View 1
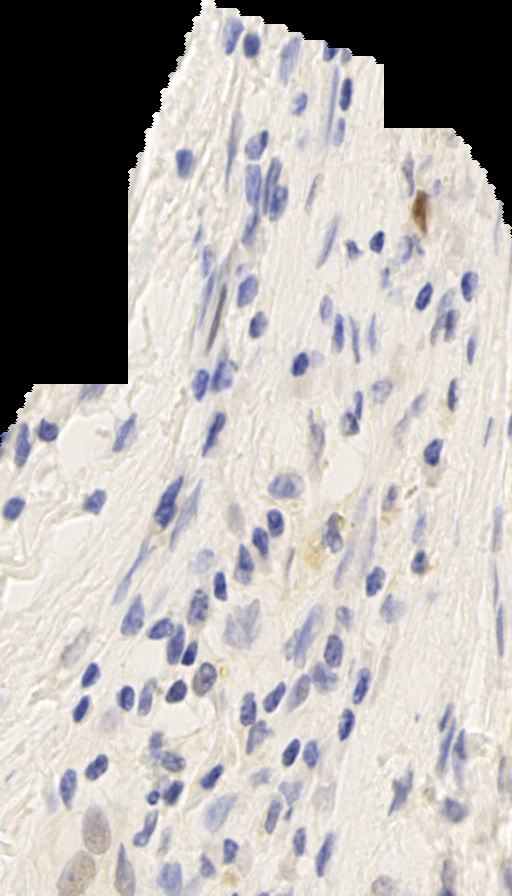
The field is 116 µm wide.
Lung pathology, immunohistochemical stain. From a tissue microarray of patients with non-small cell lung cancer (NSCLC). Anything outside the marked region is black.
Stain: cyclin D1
Tissue: stroma
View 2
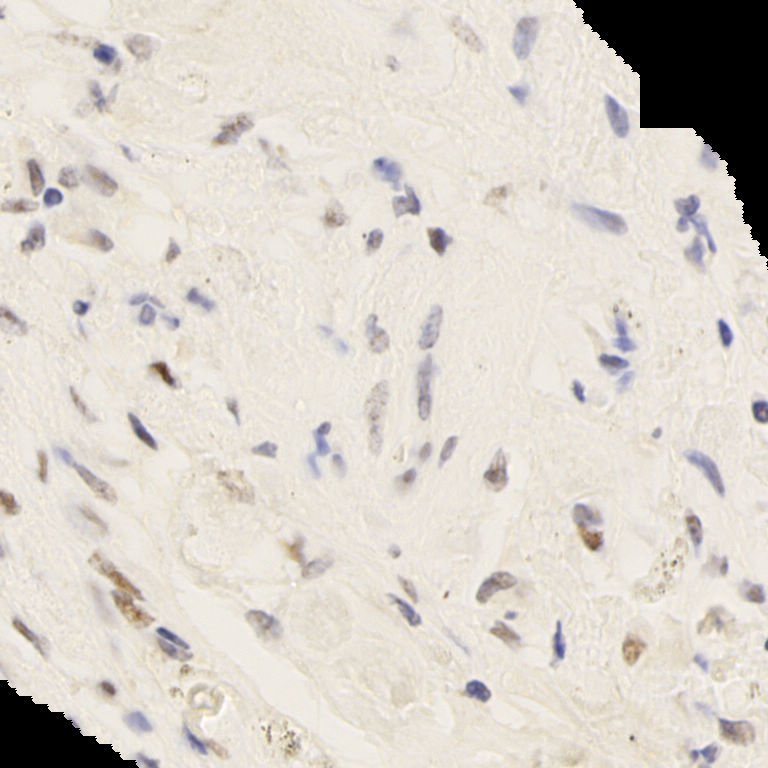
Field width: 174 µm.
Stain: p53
Tissue: stroma
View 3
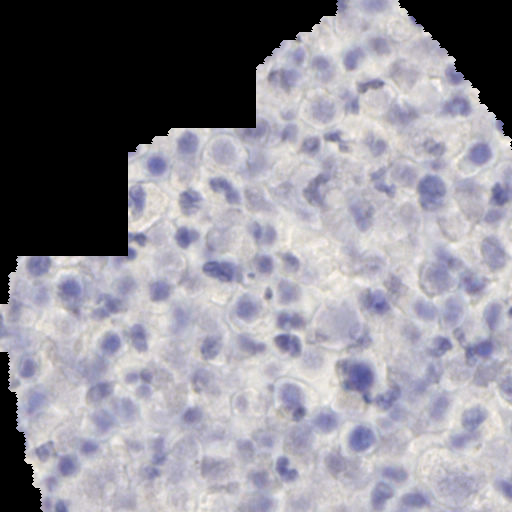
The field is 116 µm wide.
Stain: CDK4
Tissue: necrosis